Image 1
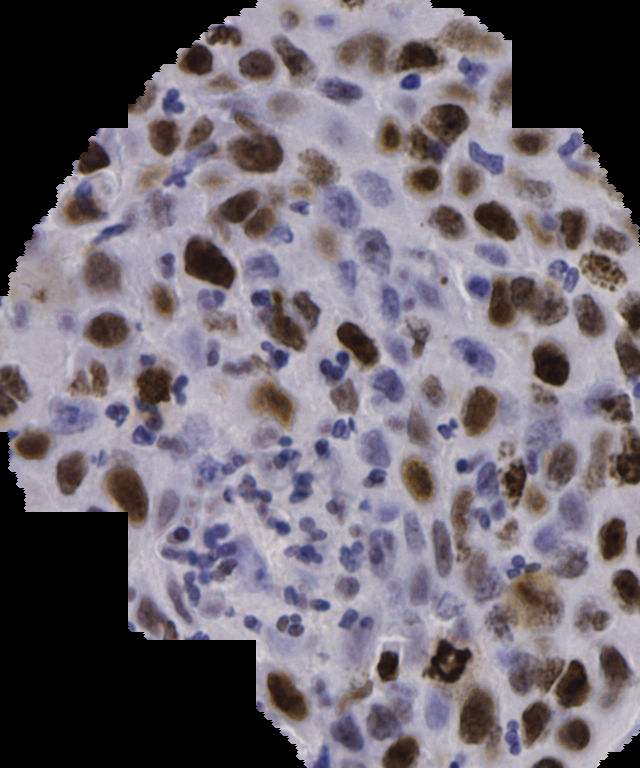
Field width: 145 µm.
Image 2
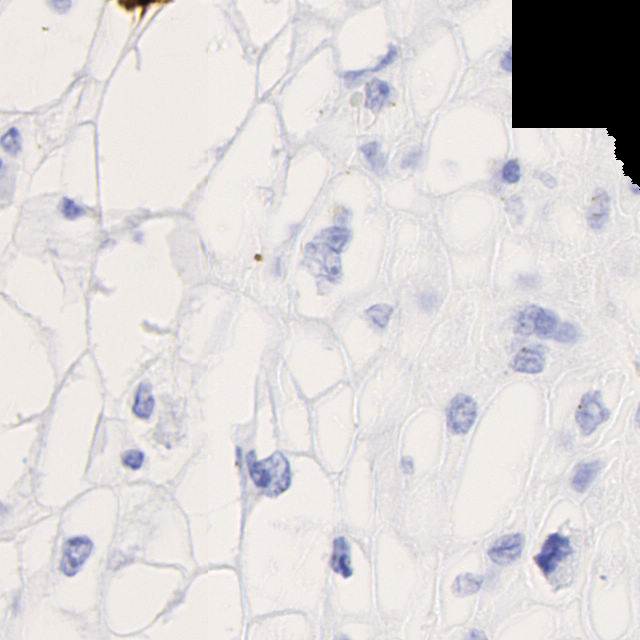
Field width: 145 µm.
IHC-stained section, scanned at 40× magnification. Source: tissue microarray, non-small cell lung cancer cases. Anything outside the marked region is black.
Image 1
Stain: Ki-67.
The region was marked as tumor tissue.
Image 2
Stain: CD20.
Tumor tissue.